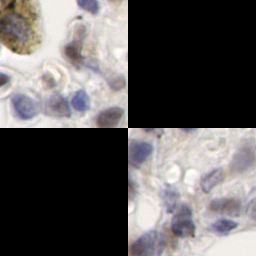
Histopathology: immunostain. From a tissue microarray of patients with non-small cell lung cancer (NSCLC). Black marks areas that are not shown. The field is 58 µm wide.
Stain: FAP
Tissue: alveoli